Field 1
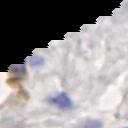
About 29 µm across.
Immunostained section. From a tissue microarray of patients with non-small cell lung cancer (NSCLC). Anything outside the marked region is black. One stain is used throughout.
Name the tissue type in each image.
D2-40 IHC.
Alveoli.
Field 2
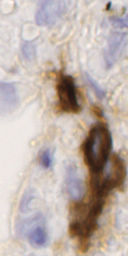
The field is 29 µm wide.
Alveoli.